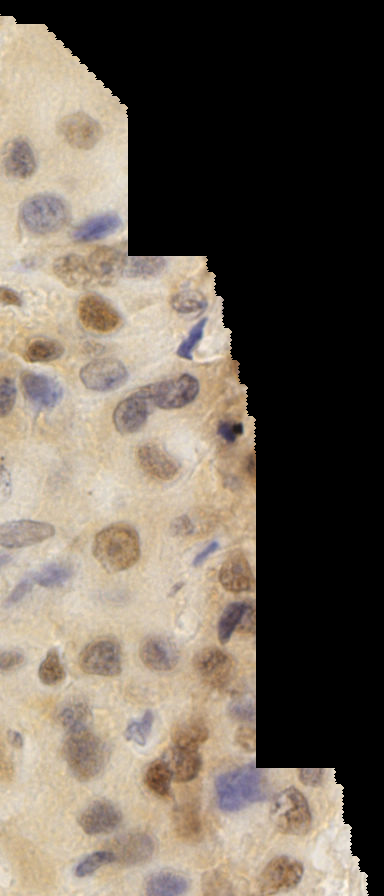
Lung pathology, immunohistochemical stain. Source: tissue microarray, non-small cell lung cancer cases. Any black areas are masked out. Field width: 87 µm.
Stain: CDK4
Tissue: tumor